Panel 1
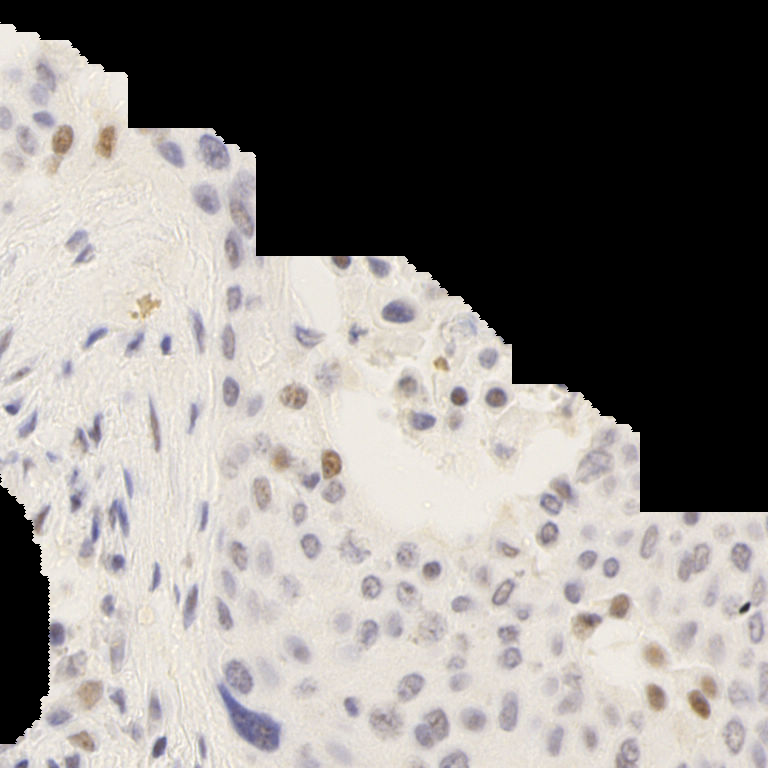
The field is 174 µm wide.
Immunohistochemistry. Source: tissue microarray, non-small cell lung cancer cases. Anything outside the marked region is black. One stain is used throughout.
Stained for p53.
{"tissue": "tumor"}
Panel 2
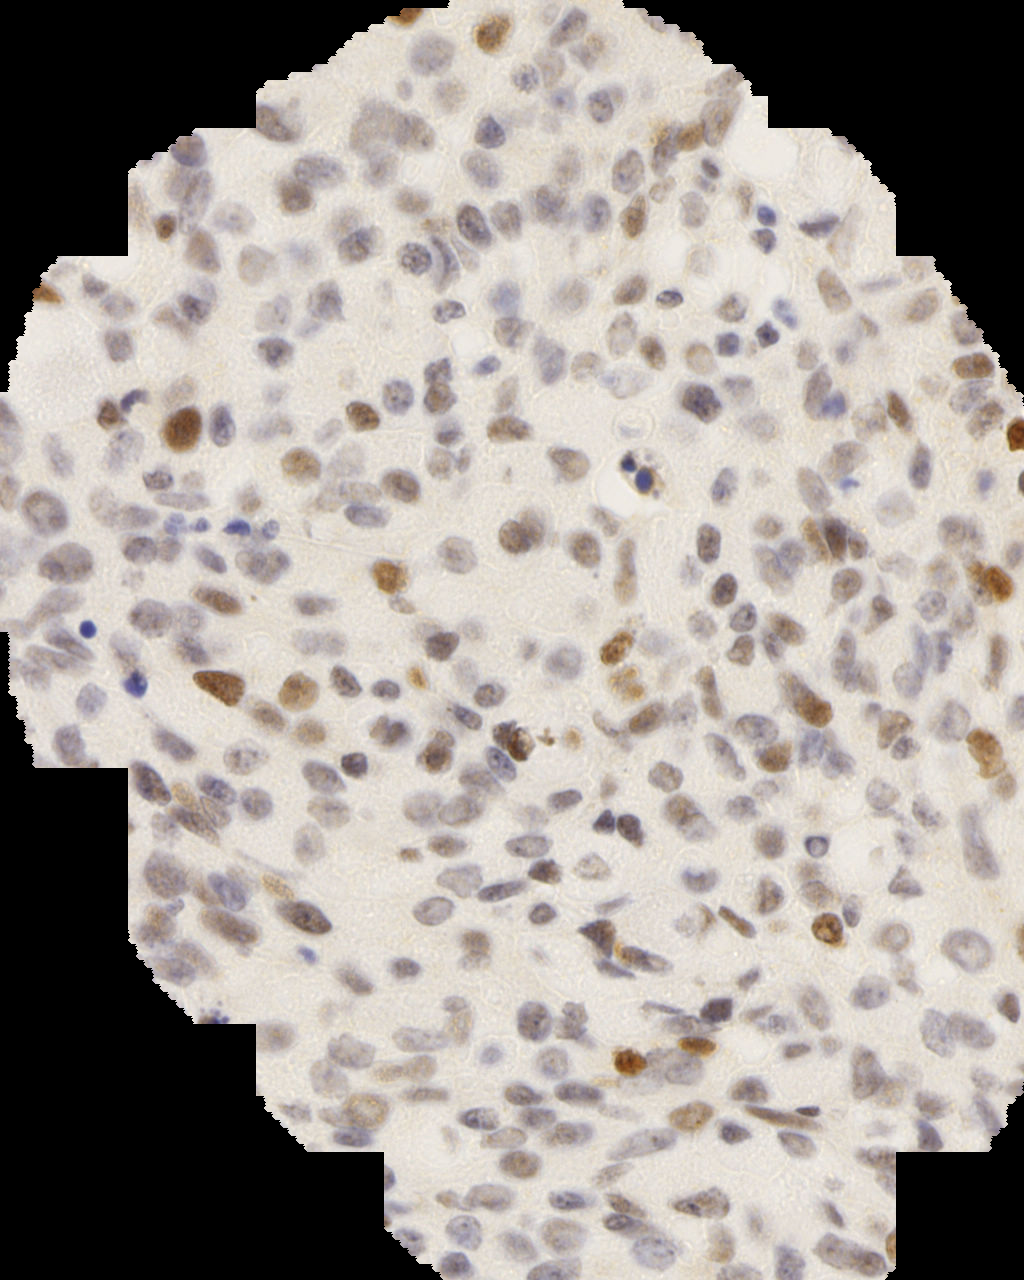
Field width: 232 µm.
{"tissue": "tumor"}